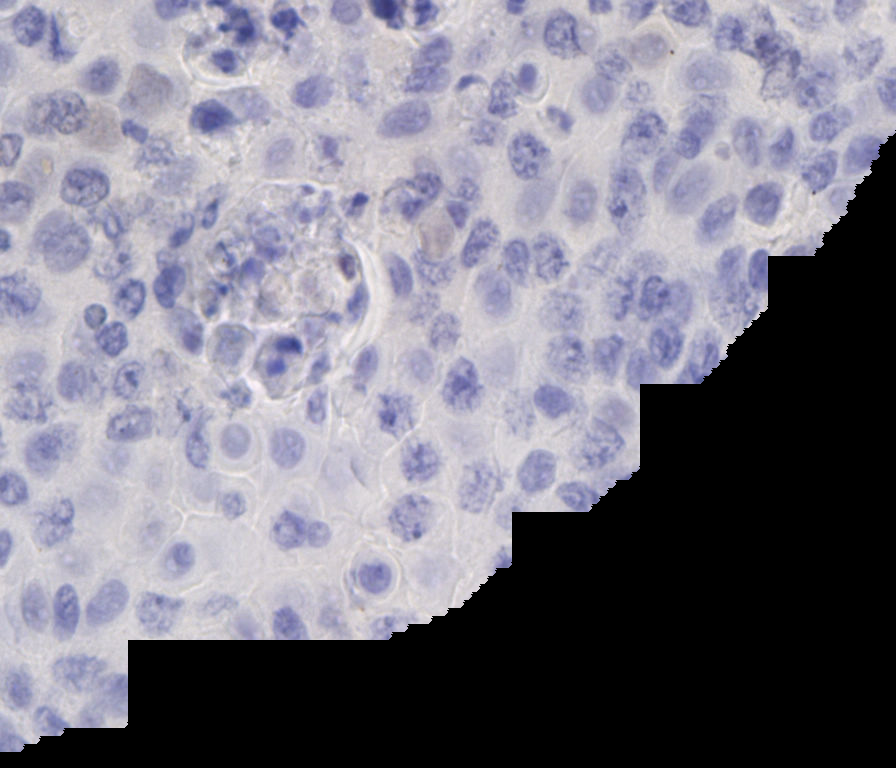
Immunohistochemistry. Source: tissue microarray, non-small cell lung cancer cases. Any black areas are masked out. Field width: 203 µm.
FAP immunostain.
The field consists mainly of tumor cells.